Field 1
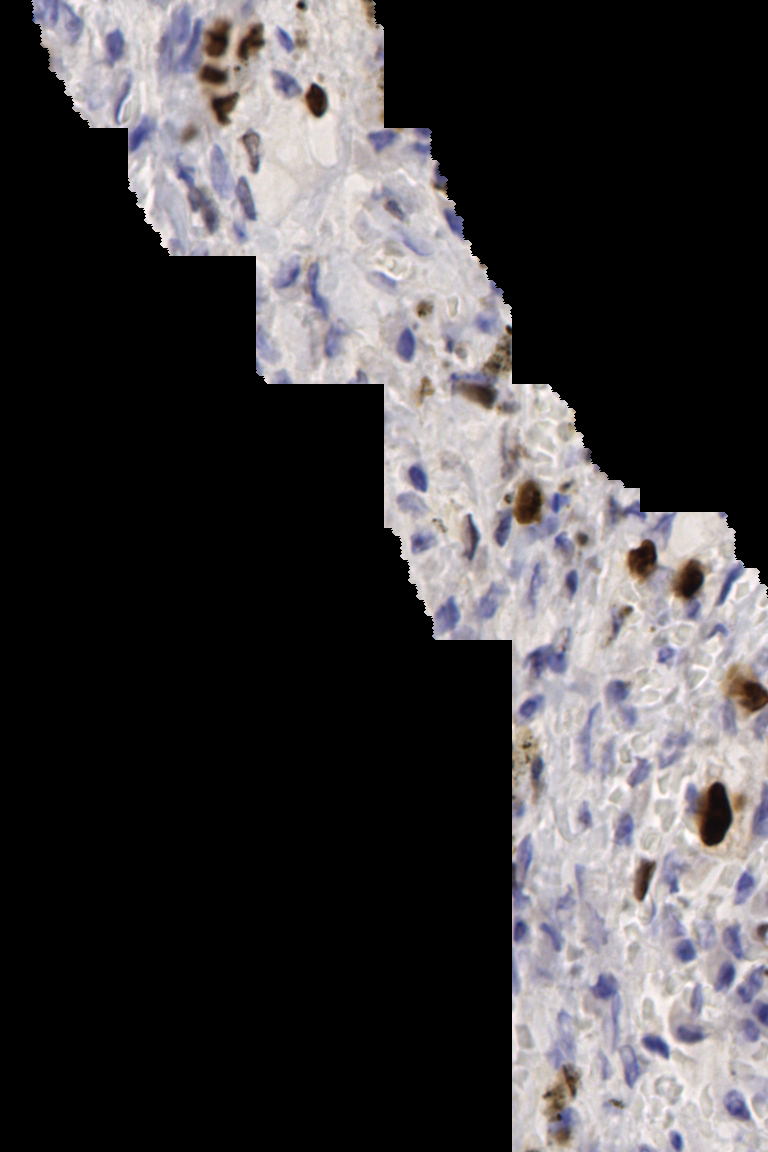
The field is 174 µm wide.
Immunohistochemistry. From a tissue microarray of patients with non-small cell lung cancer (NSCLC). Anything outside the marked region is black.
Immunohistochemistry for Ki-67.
Stromal tissue.
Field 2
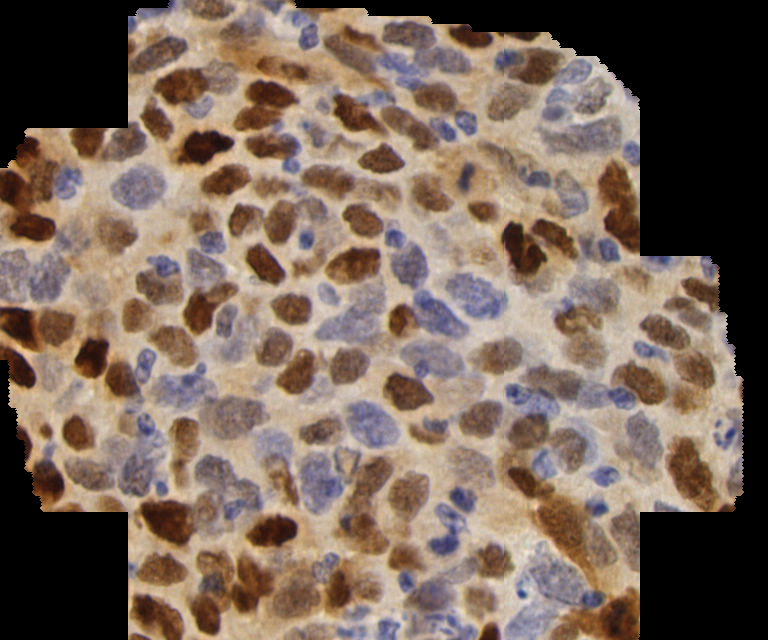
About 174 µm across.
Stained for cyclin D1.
This field shows tumor tissue.
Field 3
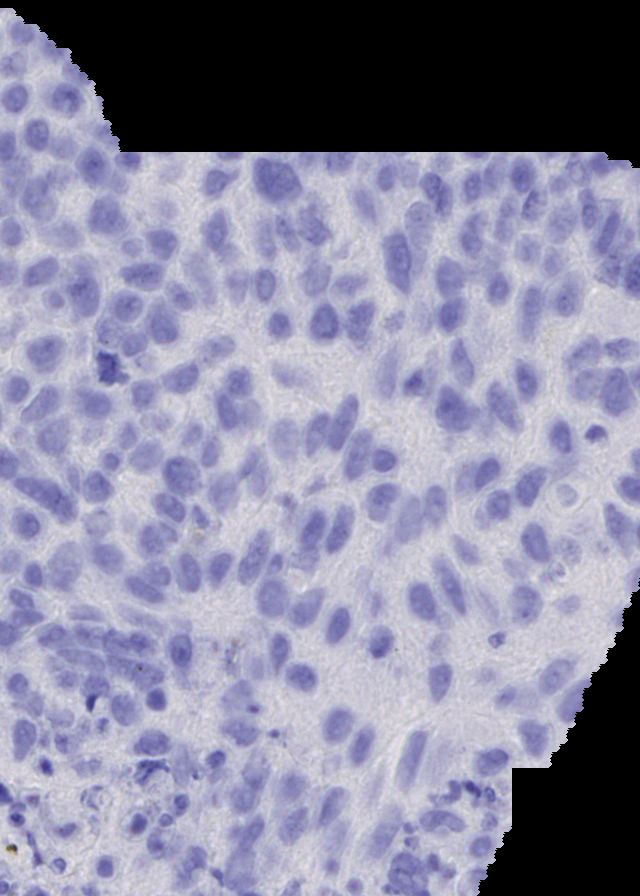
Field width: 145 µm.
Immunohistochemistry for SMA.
The field consists mainly of tumor tissue.